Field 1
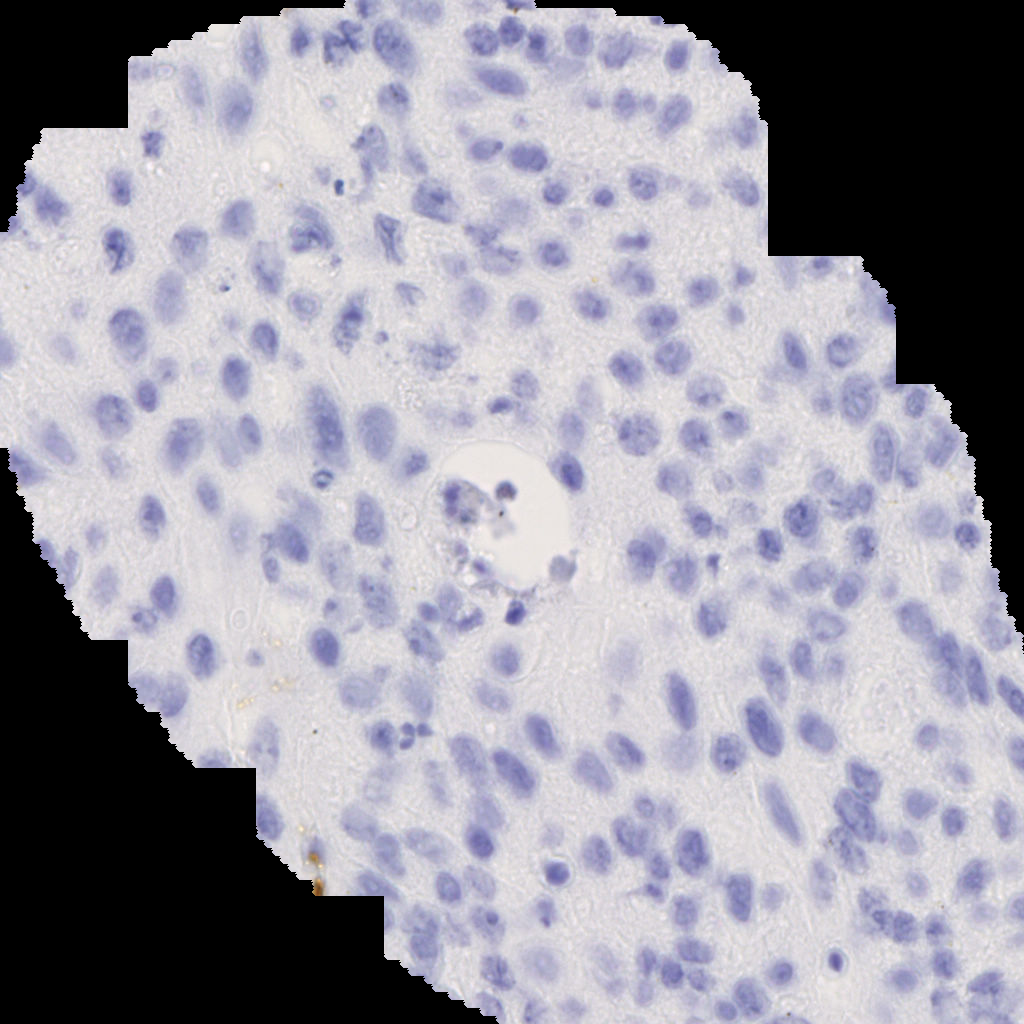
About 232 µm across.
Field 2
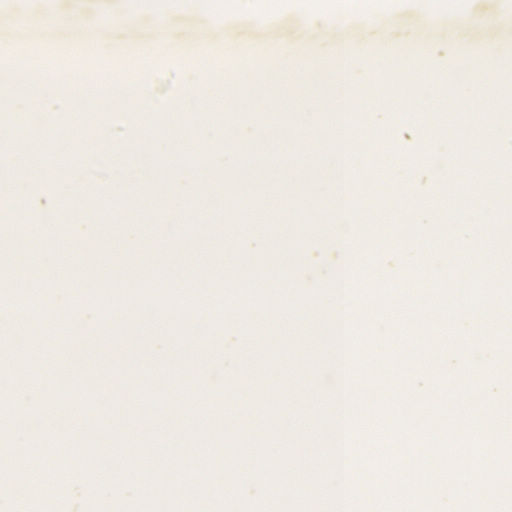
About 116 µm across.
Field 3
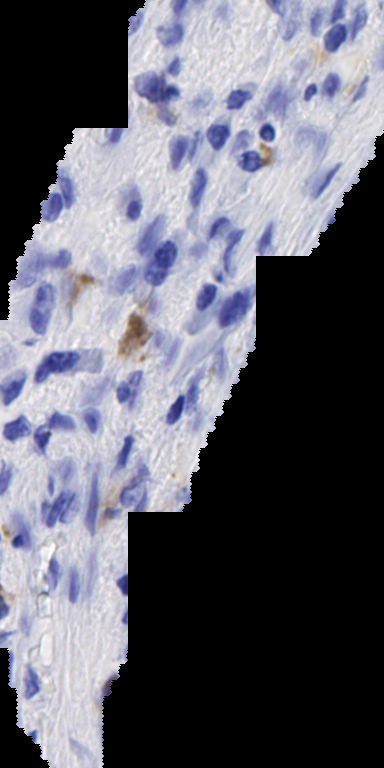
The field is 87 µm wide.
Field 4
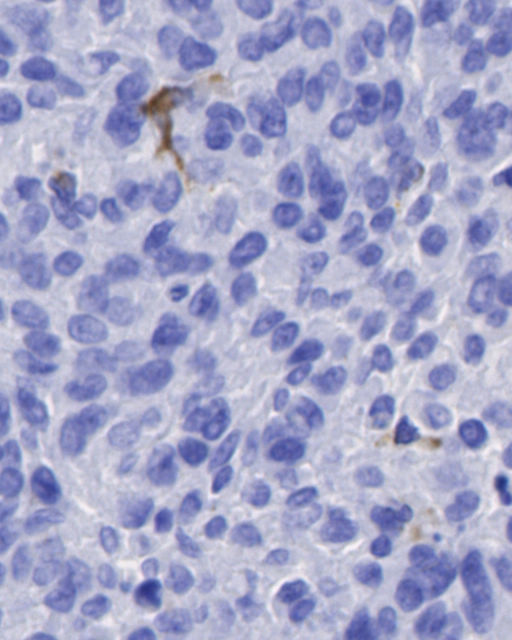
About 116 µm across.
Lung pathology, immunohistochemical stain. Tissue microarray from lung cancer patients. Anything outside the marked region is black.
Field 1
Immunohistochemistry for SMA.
Tumor tissue.
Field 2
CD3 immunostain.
Labeled "background".
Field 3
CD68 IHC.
This field shows stromal tissue.
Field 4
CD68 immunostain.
Tumor tissue.